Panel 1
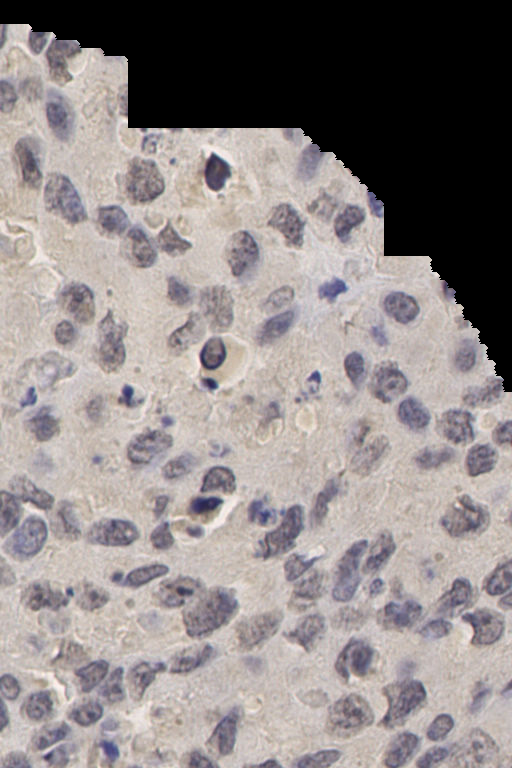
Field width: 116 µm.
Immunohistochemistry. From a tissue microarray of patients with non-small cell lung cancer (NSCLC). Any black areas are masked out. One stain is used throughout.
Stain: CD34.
{"tissue": "tumor"}
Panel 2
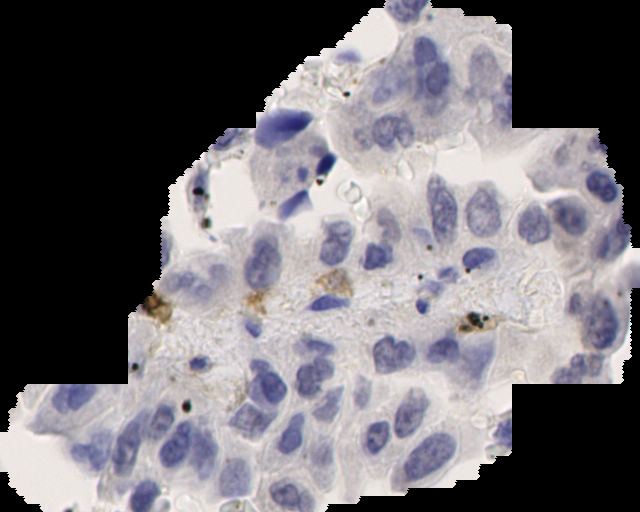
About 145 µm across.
{"tissue": "tumor"}
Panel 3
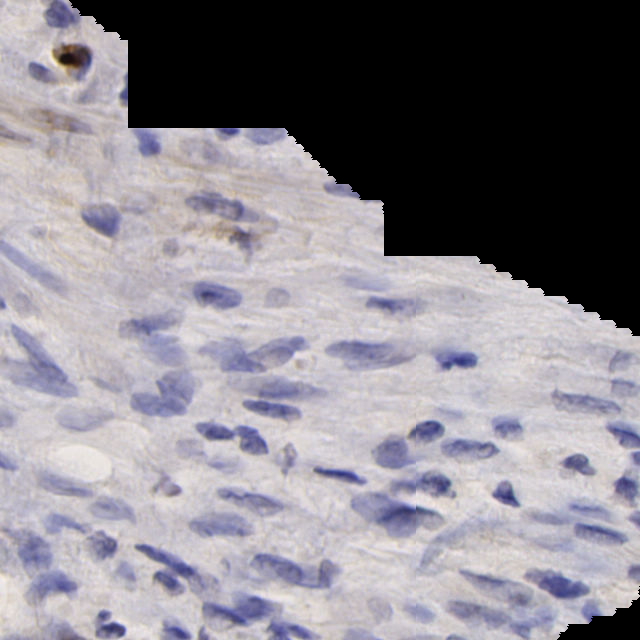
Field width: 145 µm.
{"tissue": "stroma"}
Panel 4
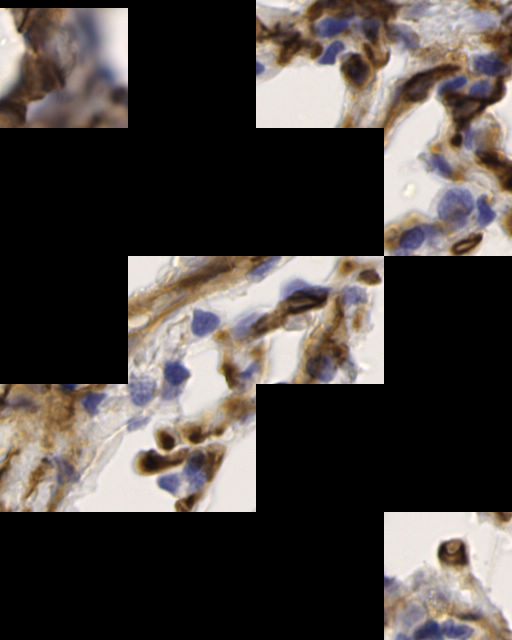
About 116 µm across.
{"tissue": "alveoli"}
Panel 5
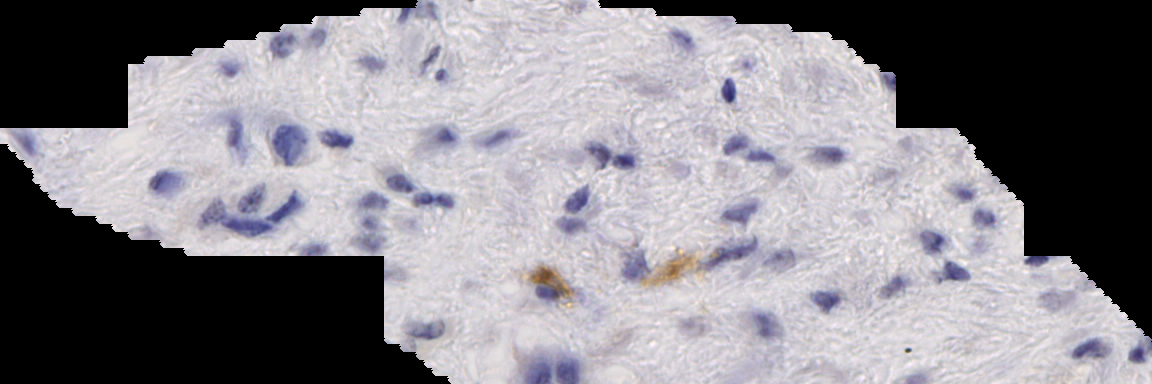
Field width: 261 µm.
{"tissue": "stroma"}
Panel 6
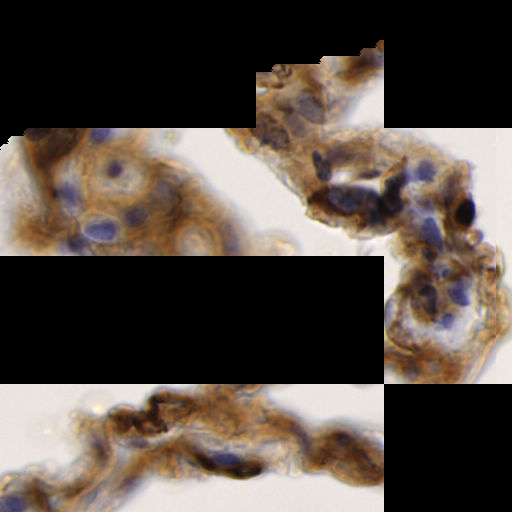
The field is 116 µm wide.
{"tissue": "alveoli"}